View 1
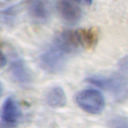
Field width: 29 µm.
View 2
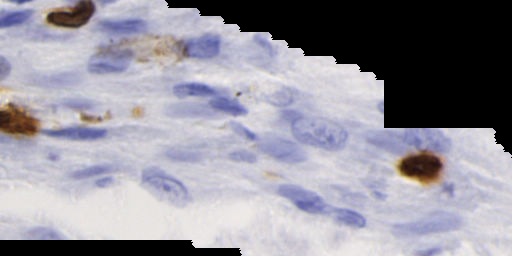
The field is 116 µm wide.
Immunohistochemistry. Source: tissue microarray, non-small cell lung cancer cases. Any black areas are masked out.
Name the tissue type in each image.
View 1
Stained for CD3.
Alveolar tissue.
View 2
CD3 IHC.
Stromal tissue.